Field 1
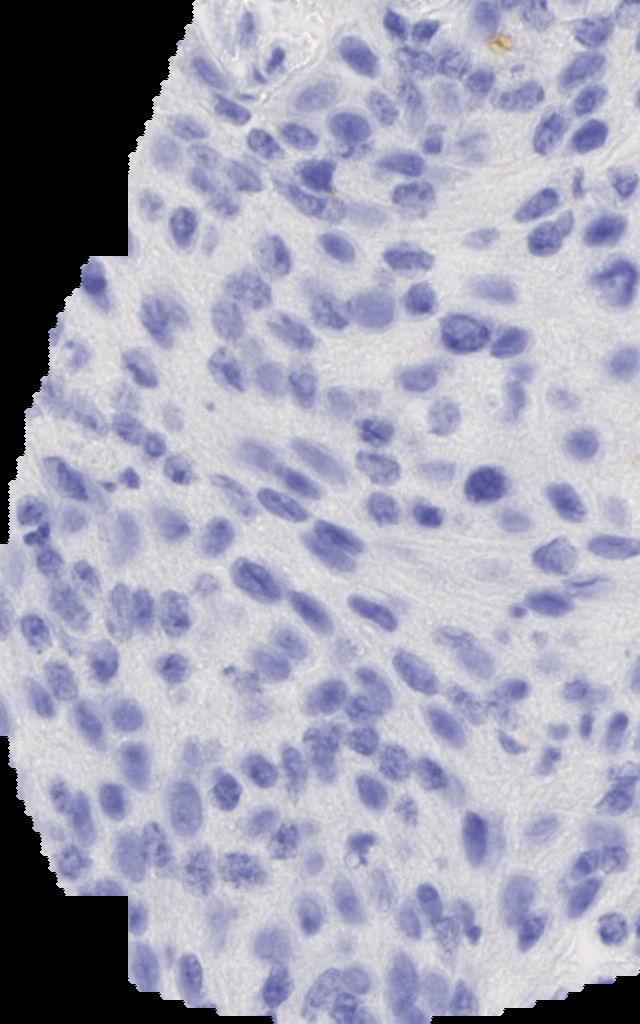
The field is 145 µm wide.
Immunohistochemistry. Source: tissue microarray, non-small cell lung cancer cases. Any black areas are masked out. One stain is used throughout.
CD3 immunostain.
The region was marked as tumor.
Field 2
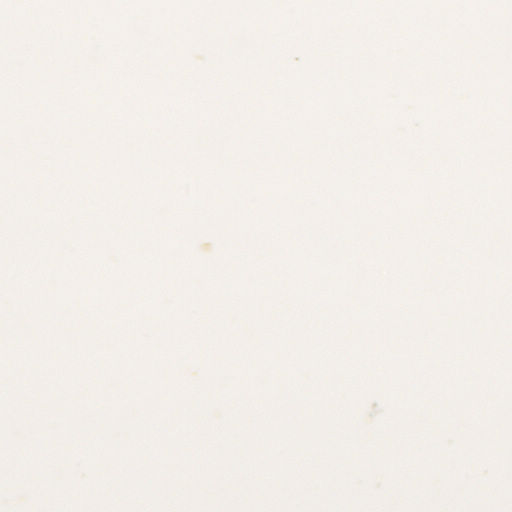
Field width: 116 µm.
Background.
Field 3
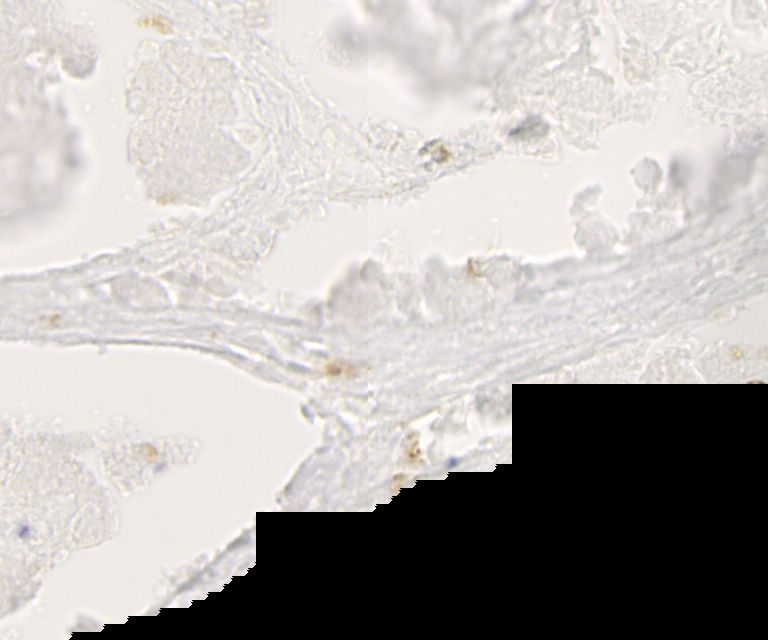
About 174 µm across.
This field shows necrosis.